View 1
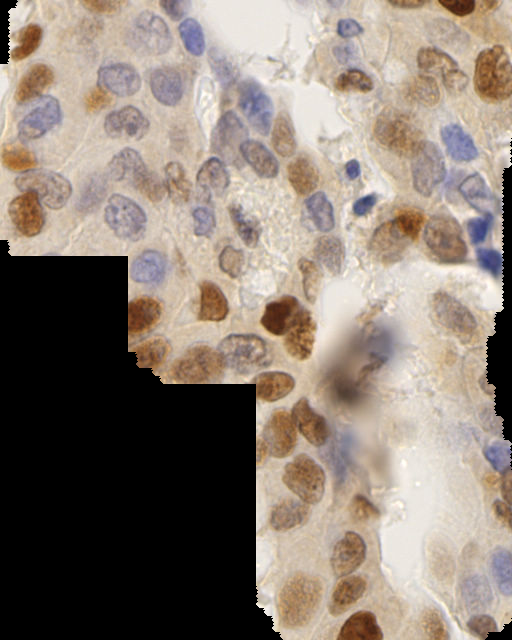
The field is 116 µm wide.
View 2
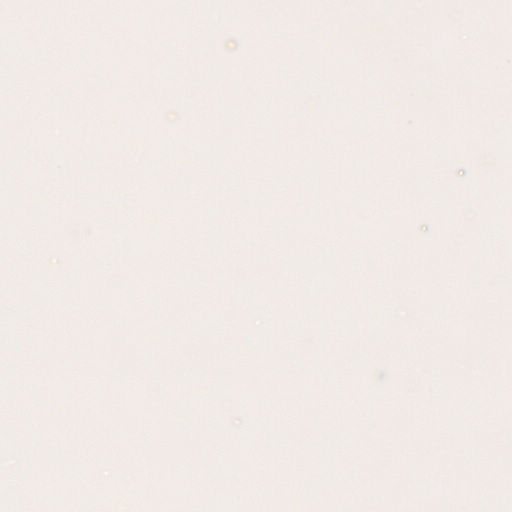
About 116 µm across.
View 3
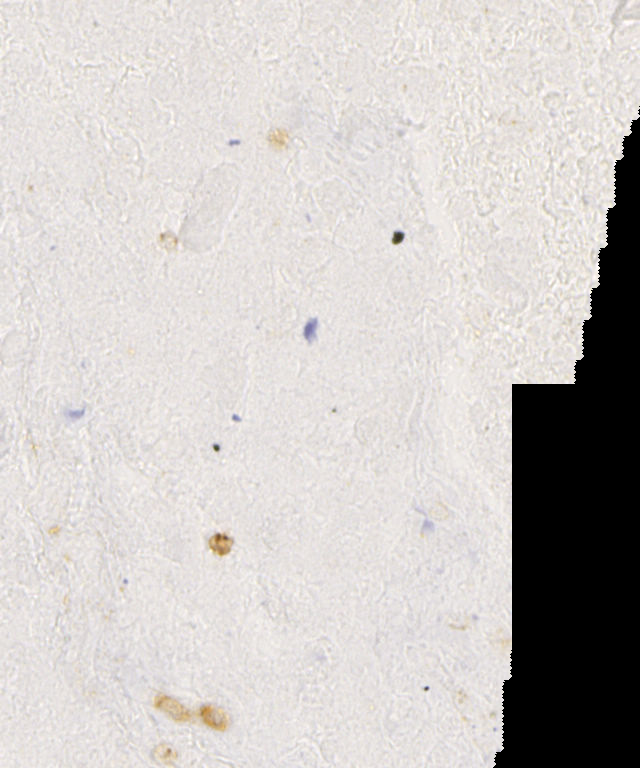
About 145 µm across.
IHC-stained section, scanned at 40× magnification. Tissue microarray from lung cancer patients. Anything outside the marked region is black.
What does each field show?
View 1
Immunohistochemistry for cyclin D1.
Tumor.
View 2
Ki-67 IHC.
Background.
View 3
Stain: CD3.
Necrotic tissue.